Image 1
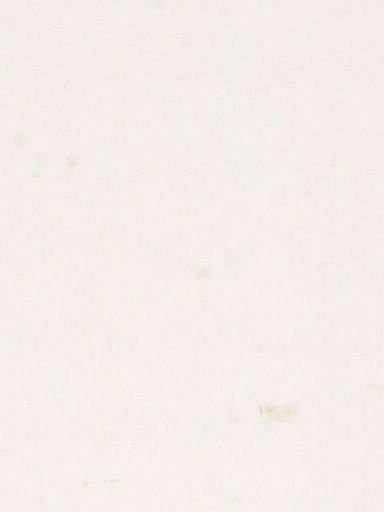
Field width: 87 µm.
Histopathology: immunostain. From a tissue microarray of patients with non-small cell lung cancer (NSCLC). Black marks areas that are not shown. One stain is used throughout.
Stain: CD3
Tissue: background
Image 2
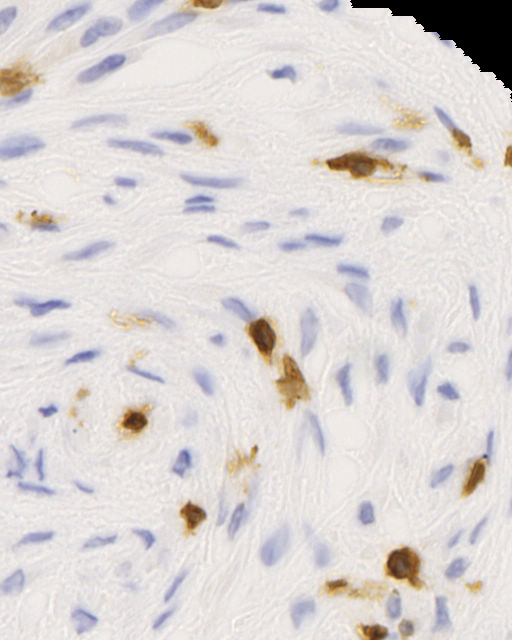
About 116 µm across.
Tissue: stroma